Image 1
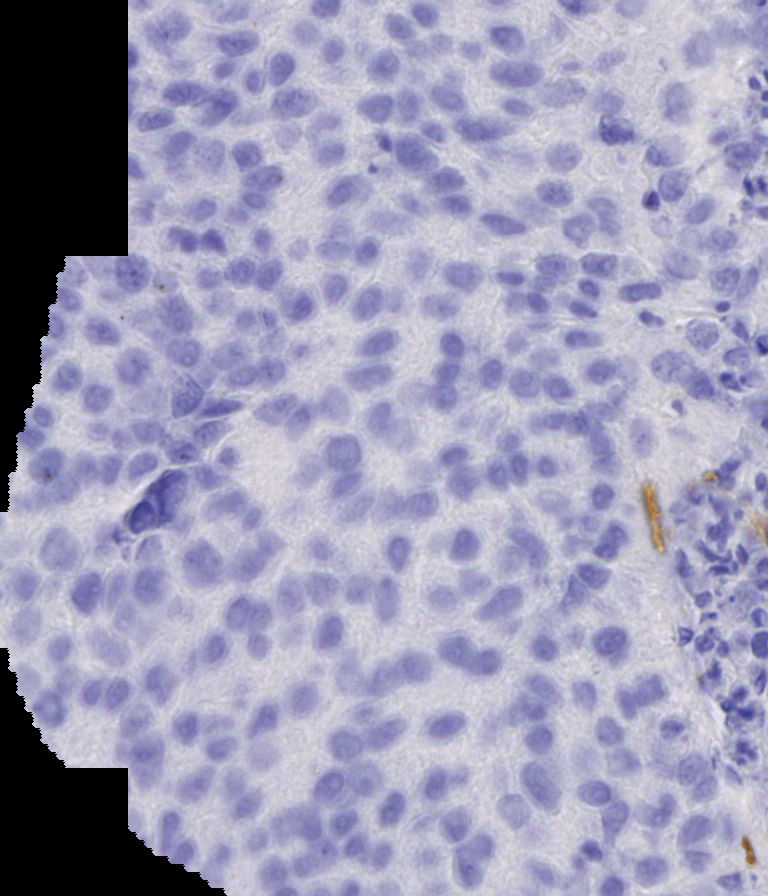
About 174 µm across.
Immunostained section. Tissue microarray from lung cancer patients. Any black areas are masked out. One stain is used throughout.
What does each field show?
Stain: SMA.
Tumor cells.
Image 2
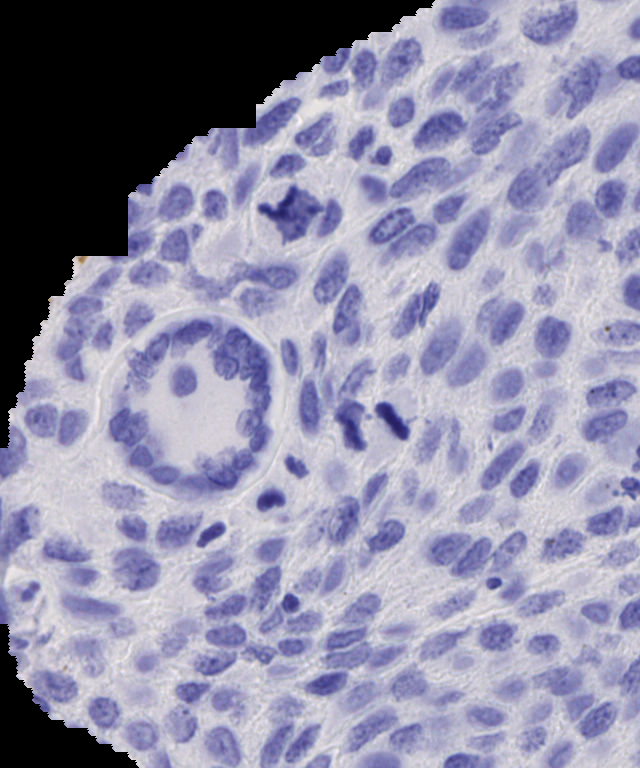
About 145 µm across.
Tumor cells.
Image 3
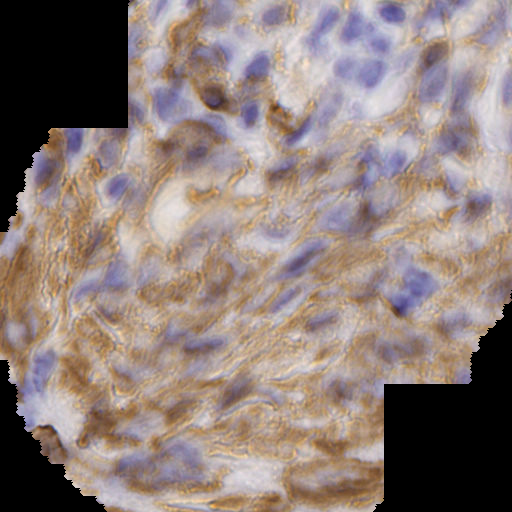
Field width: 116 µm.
Stromal tissue.
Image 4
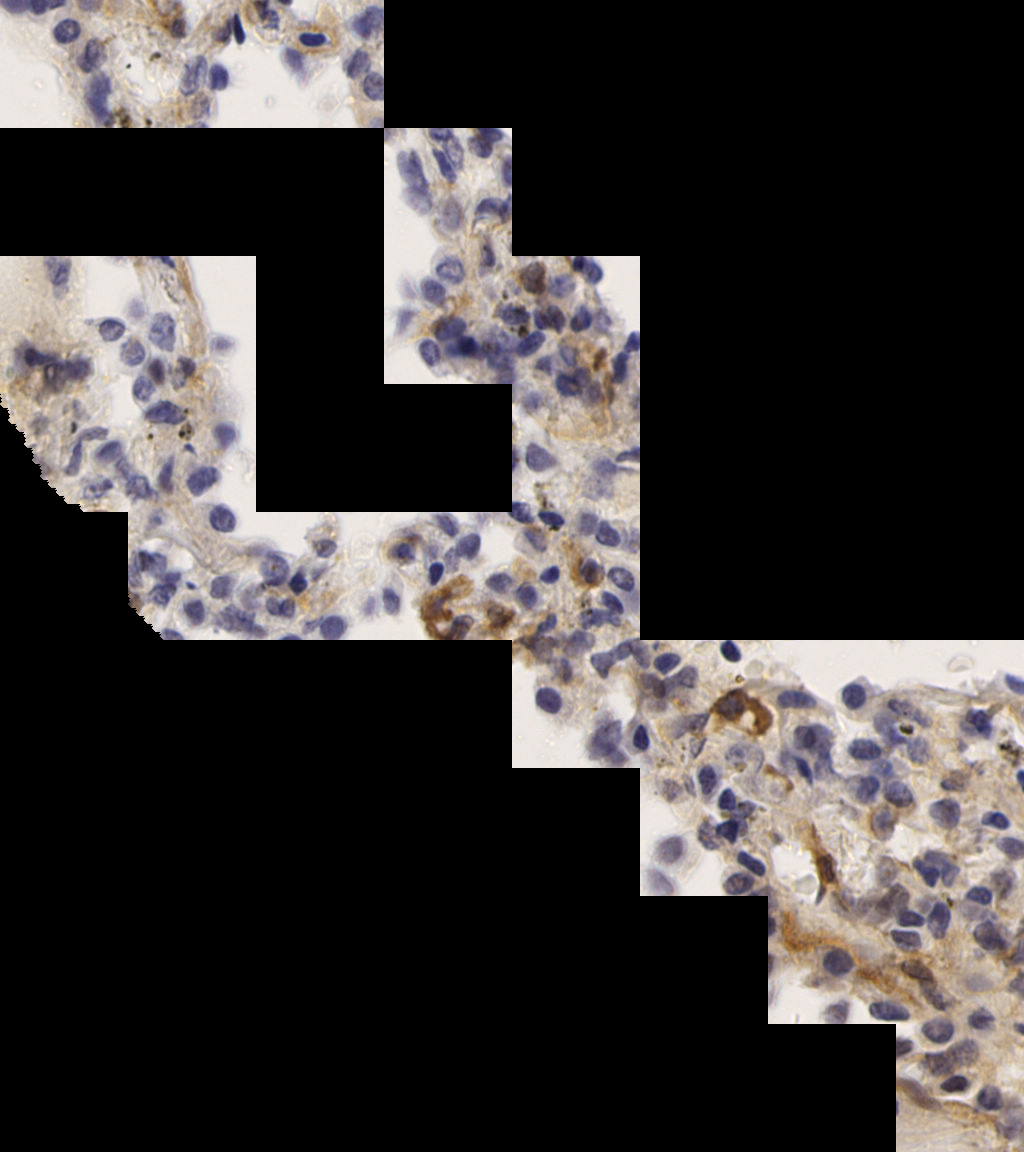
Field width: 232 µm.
Alveolar tissue.